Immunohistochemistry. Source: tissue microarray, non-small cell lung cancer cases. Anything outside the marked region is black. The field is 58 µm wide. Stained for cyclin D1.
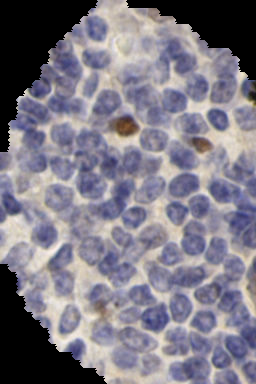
This field shows immune cells.